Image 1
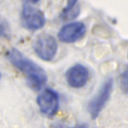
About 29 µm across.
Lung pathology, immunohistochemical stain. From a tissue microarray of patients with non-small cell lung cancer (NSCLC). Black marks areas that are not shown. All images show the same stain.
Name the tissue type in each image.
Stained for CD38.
Alveolar tissue.
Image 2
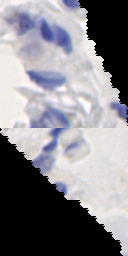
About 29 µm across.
Alveolar tissue.